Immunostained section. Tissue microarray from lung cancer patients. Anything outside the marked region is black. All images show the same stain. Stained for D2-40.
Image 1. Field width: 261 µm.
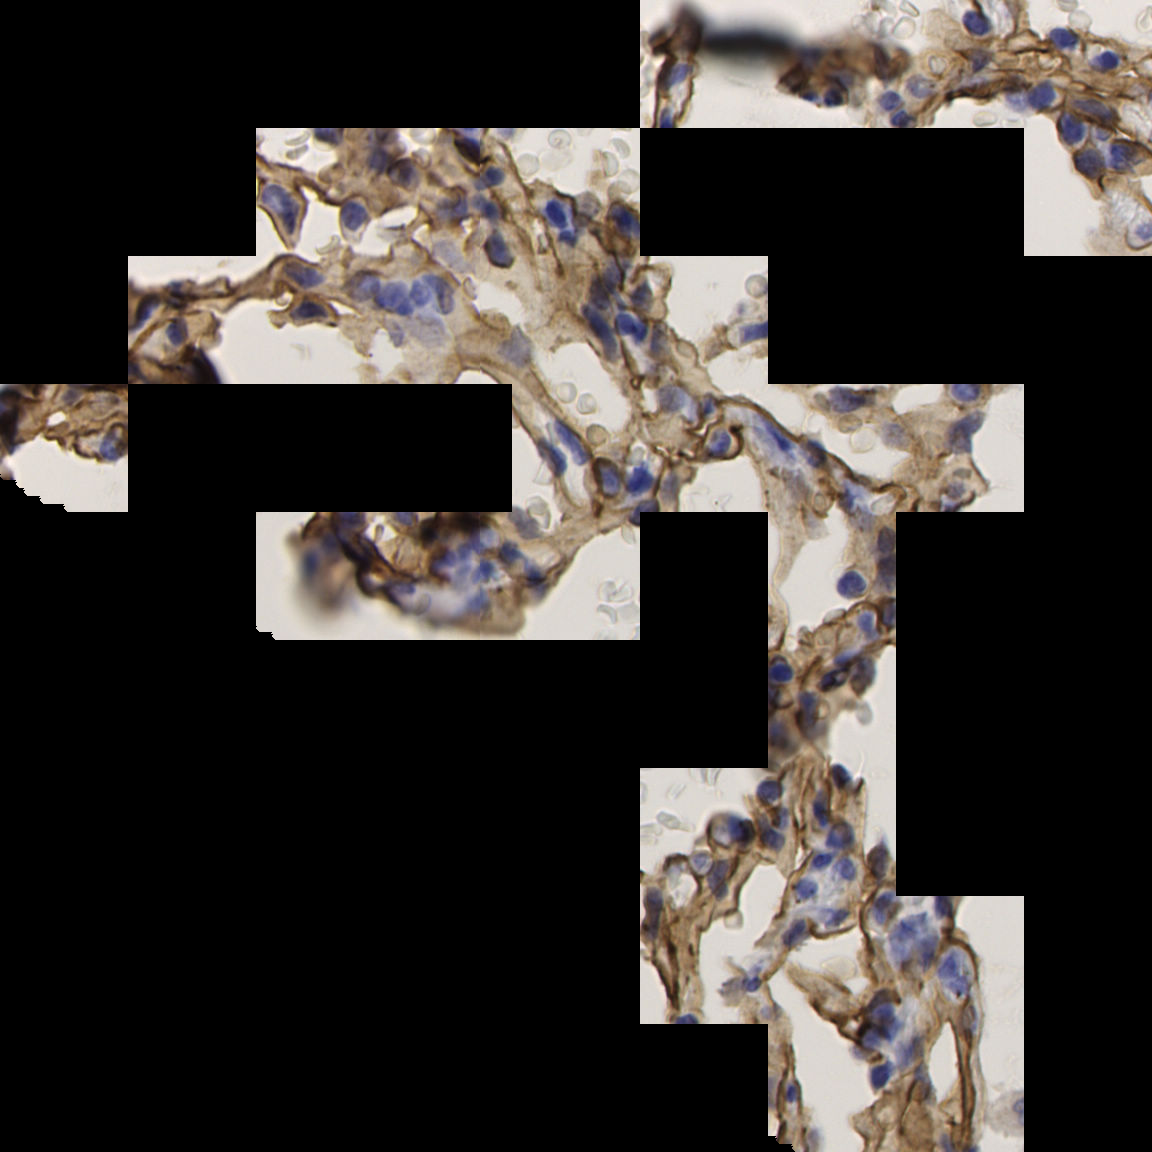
The region was marked as alveolar tissue.
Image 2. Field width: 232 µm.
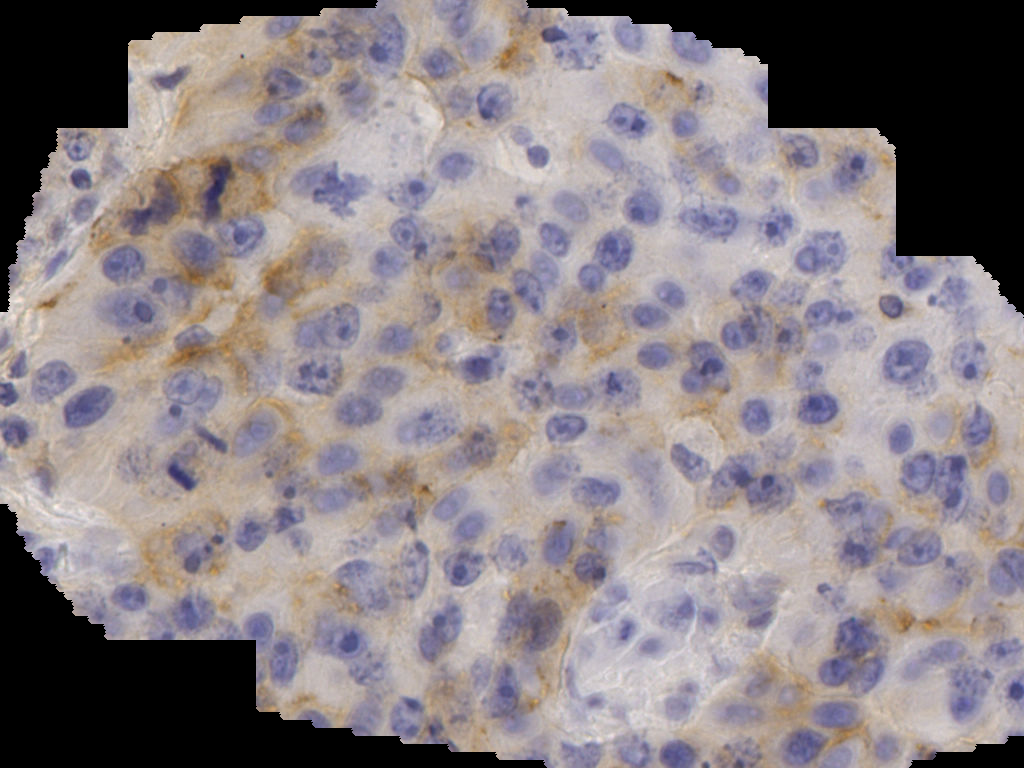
Tissue type: tumor.
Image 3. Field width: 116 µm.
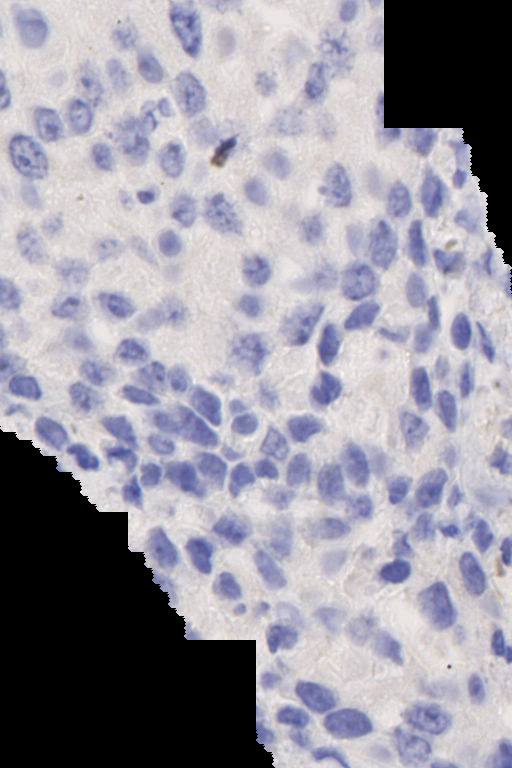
The field consists mainly of tumor.